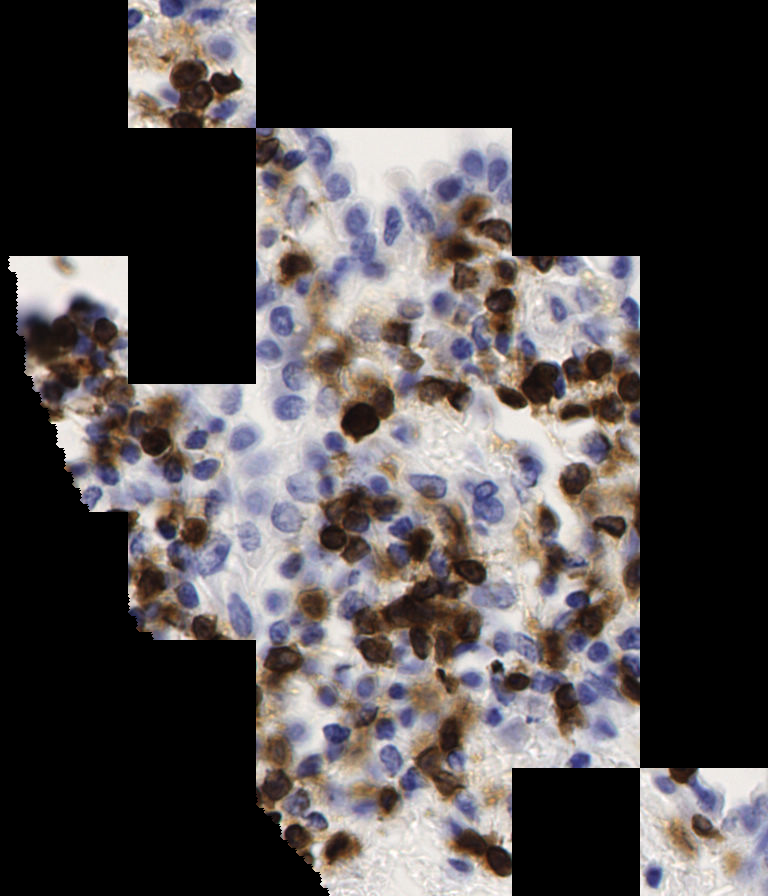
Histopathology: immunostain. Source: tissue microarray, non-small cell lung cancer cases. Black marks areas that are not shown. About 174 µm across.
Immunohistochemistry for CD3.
Predominantly alveolar tissue.